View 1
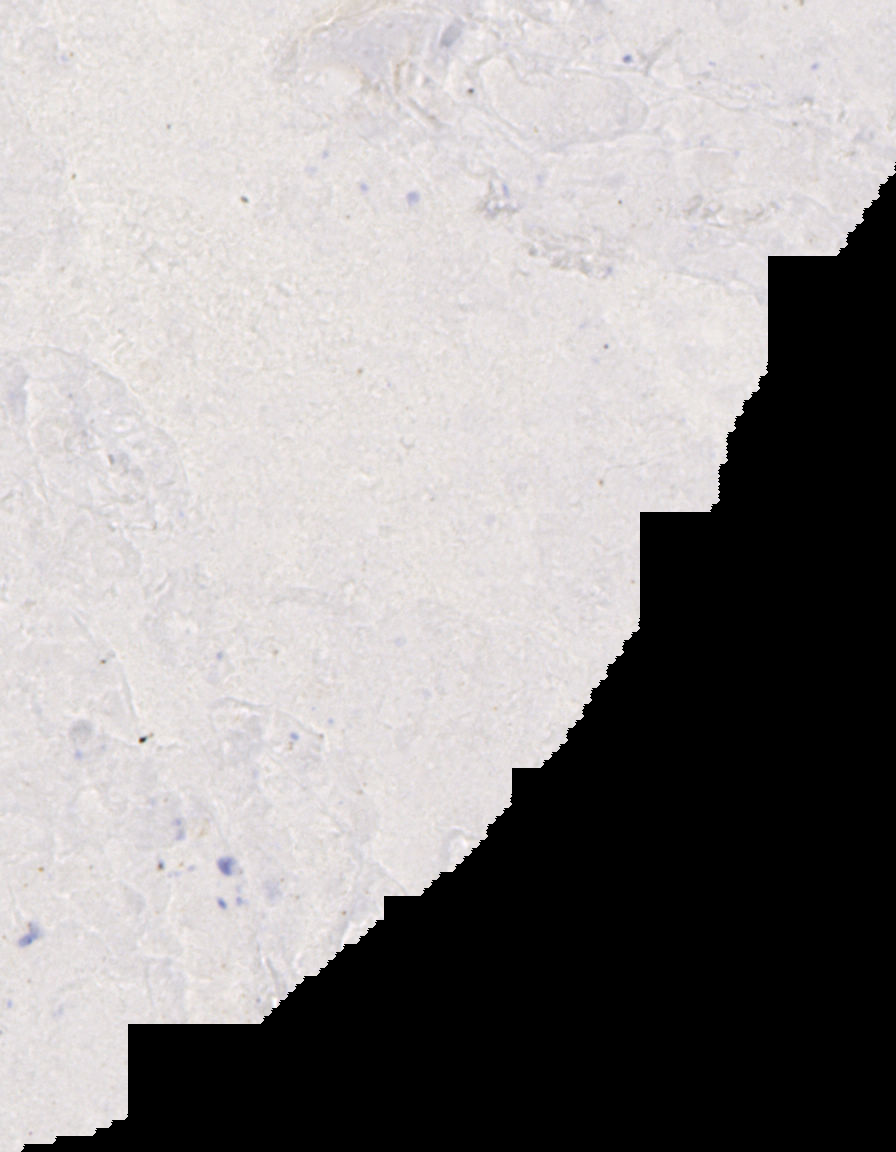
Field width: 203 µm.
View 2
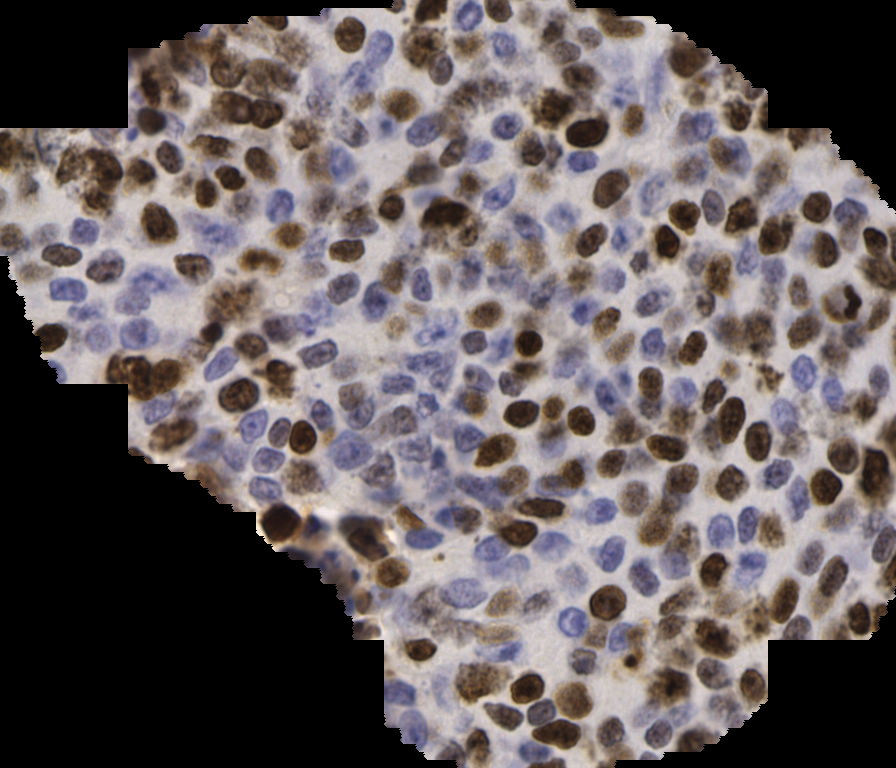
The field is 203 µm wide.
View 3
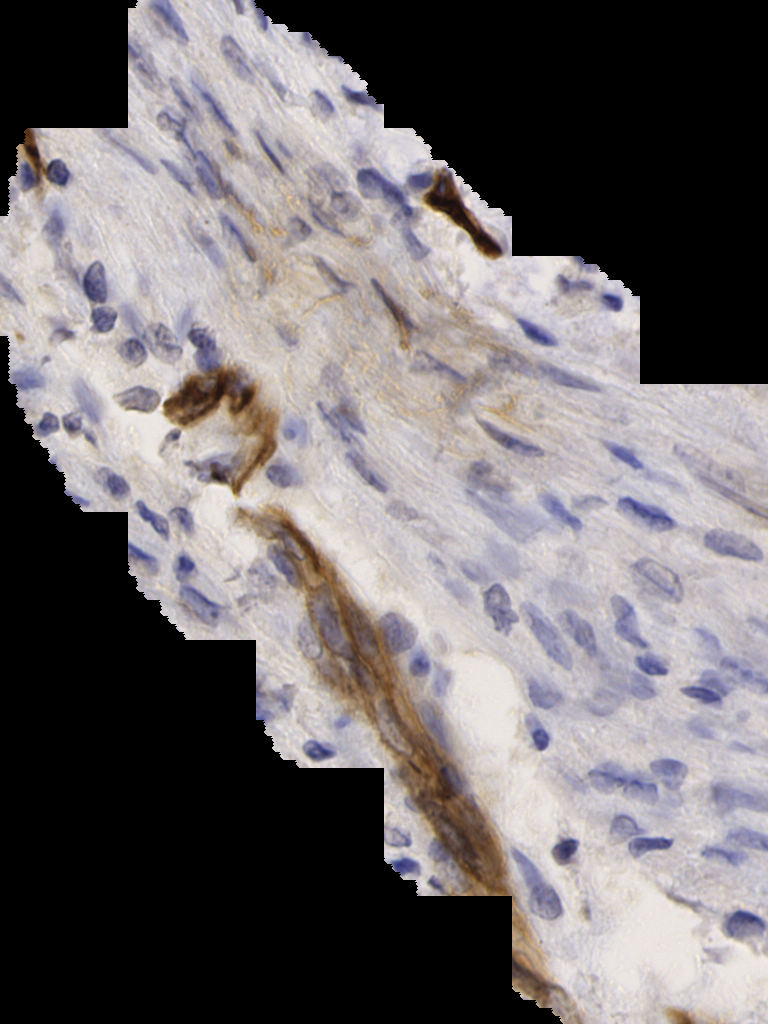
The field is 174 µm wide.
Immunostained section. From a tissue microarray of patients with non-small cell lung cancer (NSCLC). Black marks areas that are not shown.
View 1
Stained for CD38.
The field consists mainly of necrosis.
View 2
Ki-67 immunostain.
The field consists mainly of tumor cells.
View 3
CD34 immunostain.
The field consists mainly of stroma.